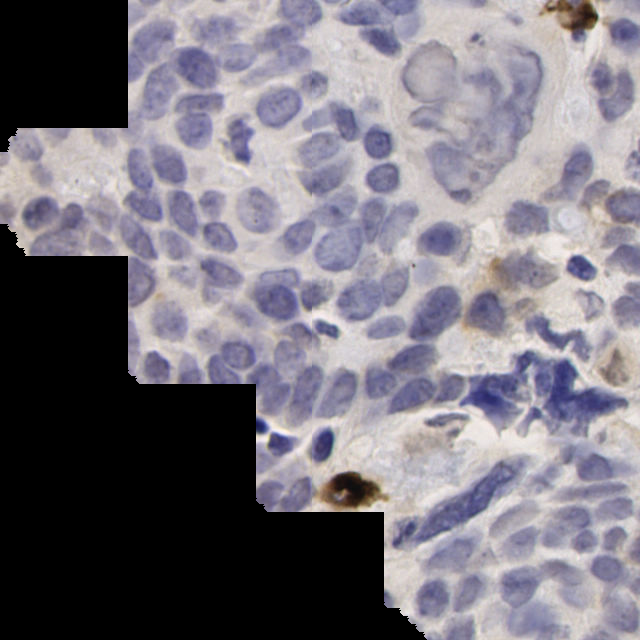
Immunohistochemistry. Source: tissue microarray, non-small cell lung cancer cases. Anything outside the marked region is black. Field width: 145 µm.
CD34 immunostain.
This field shows tumor tissue.